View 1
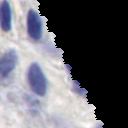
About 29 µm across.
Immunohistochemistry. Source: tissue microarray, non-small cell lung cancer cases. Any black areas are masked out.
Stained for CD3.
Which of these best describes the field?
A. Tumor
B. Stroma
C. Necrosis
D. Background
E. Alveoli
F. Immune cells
E. Alveoli
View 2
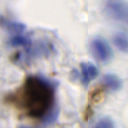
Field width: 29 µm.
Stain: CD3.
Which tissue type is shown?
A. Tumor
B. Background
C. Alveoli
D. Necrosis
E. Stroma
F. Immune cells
C. Alveoli